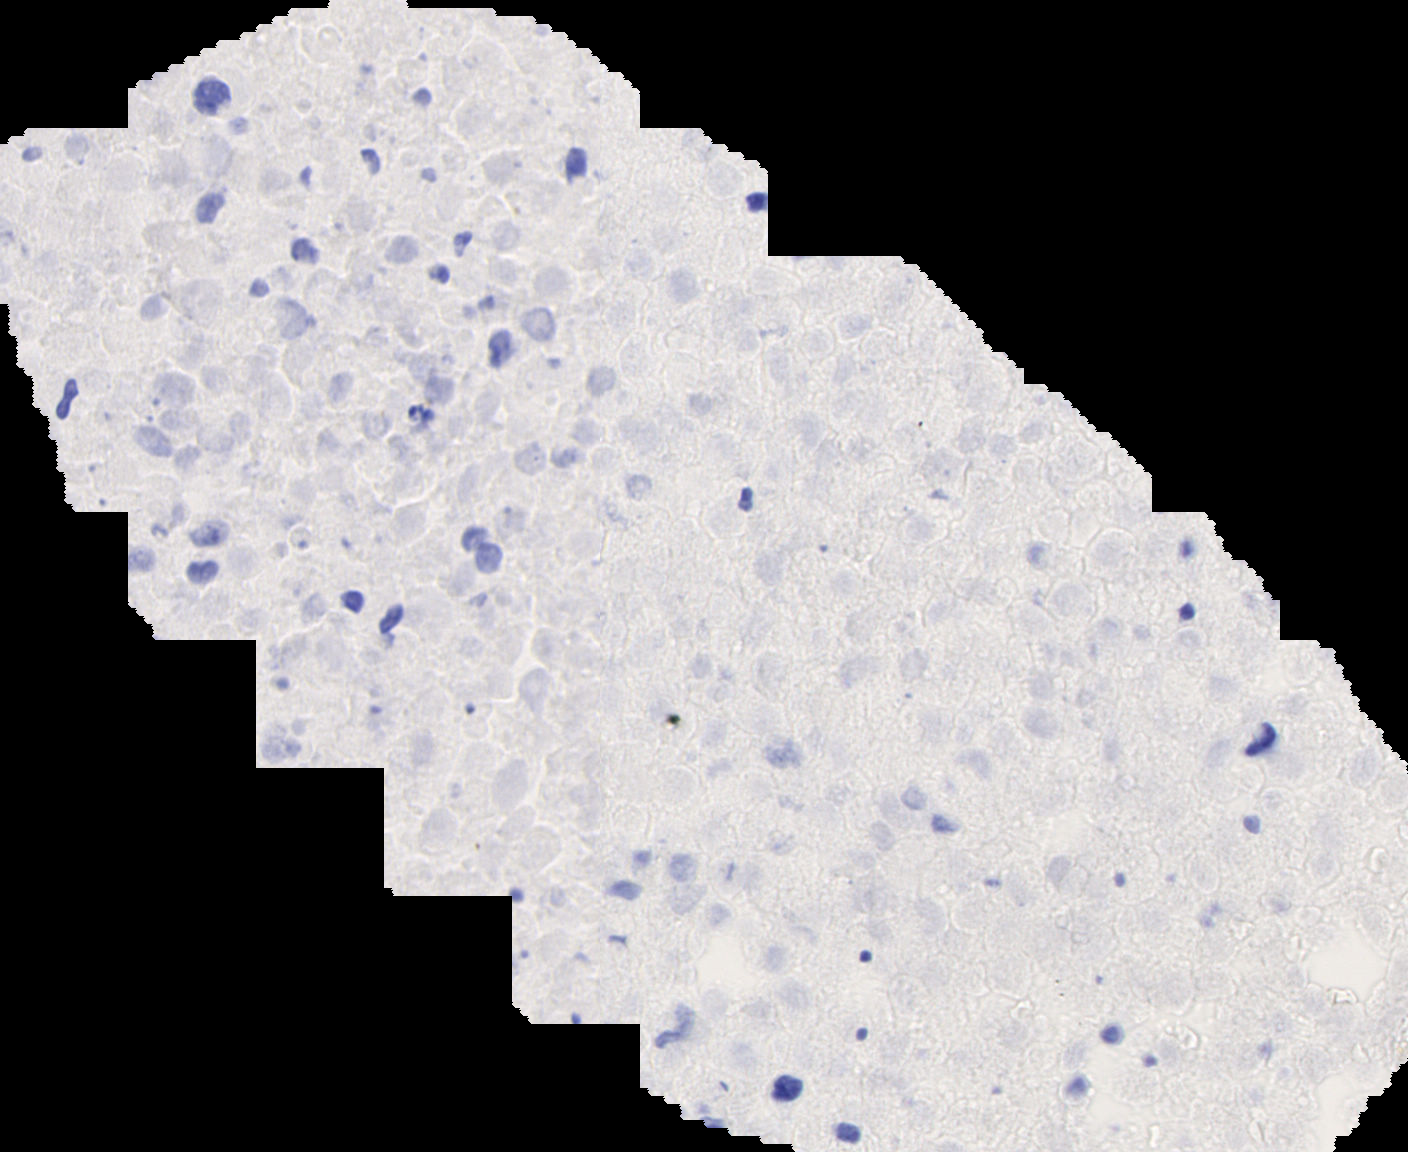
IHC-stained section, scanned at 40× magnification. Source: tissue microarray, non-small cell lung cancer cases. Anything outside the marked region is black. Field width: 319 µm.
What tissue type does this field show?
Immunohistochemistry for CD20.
Necrotic tissue.